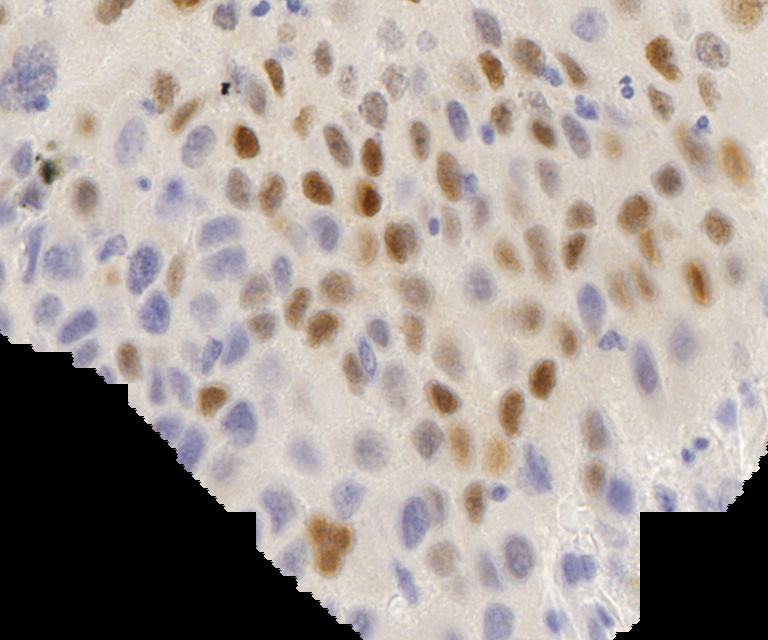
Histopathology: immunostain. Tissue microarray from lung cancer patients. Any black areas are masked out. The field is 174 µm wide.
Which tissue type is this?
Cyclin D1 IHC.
Tumor cells.